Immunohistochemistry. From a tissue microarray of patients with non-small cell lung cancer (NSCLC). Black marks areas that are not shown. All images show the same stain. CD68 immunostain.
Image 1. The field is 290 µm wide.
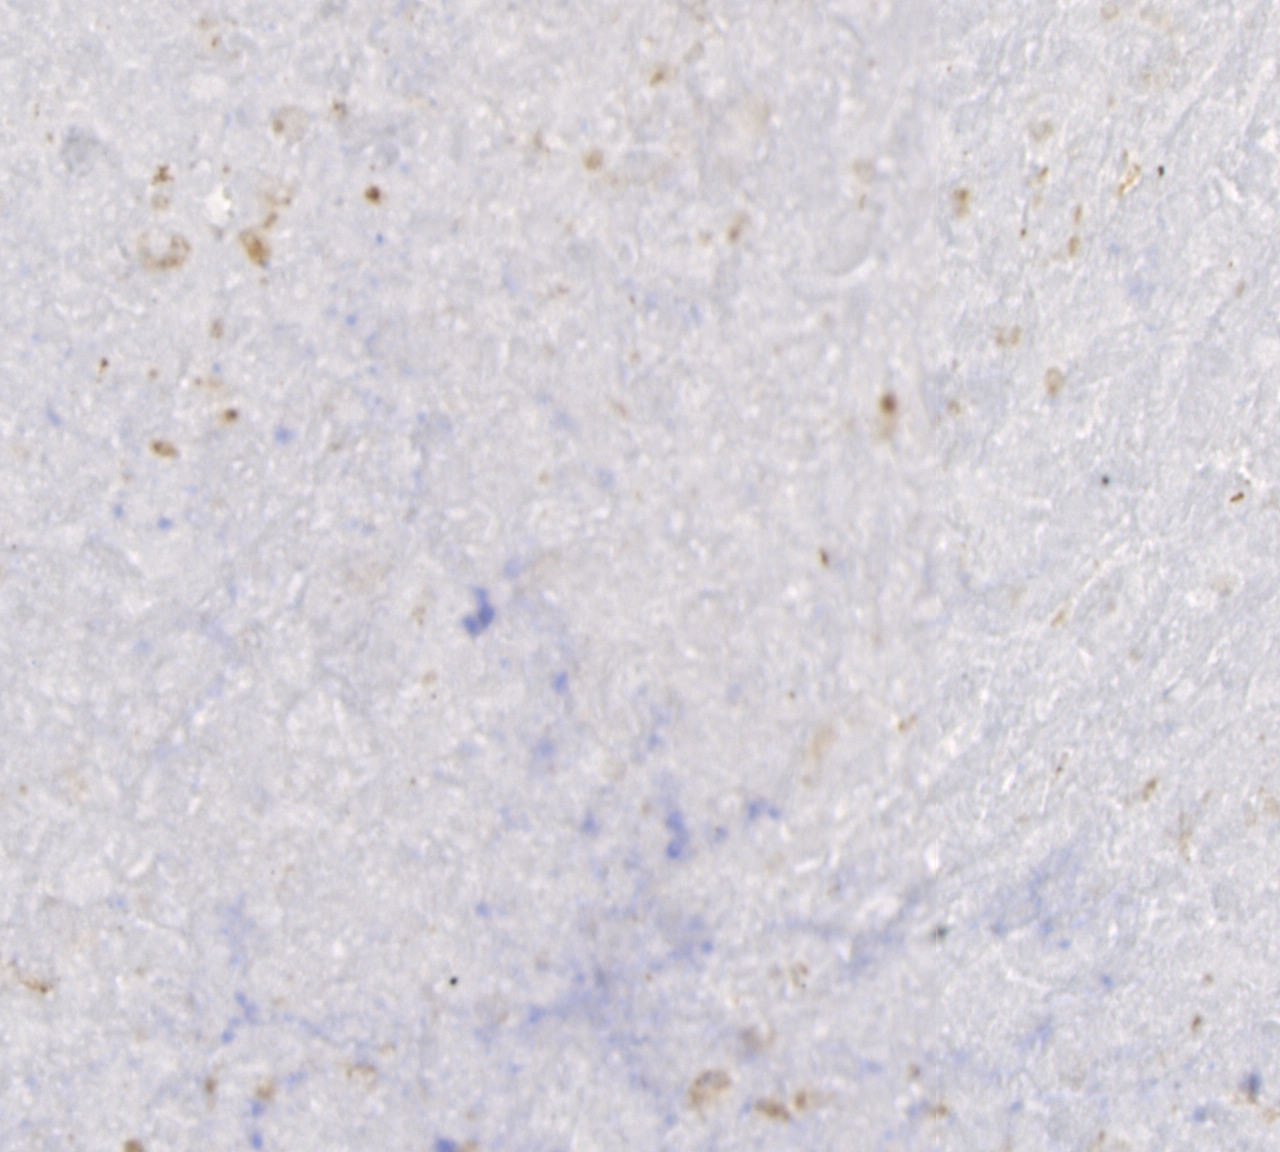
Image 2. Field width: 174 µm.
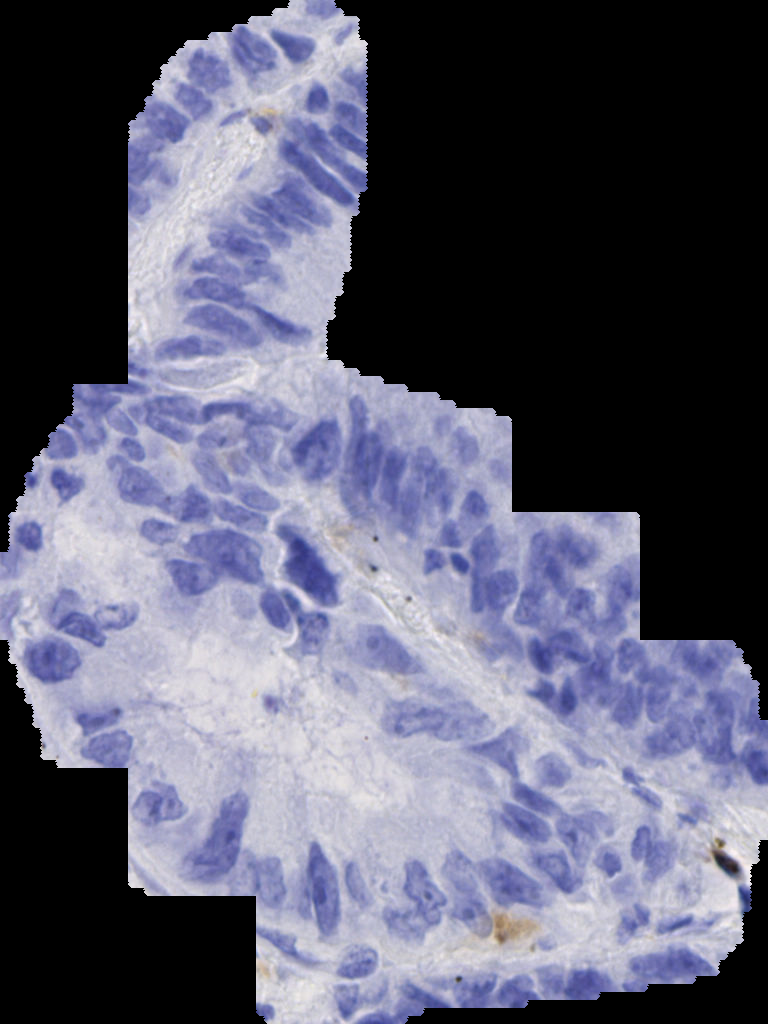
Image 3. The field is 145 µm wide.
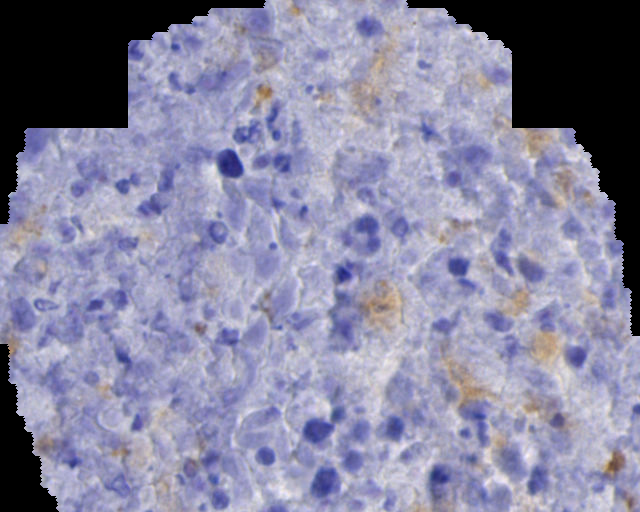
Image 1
{"tissue": "necrosis"}
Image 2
{"tissue": "tumor"}
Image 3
{"tissue": "necrosis"}